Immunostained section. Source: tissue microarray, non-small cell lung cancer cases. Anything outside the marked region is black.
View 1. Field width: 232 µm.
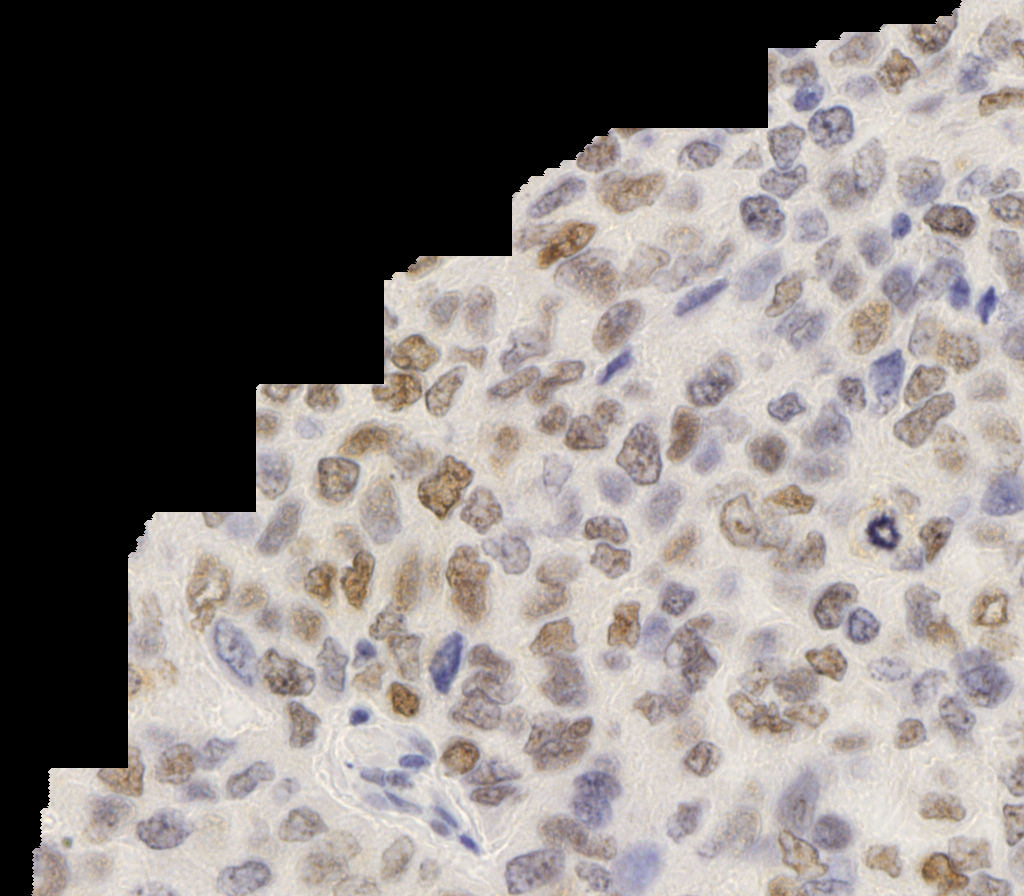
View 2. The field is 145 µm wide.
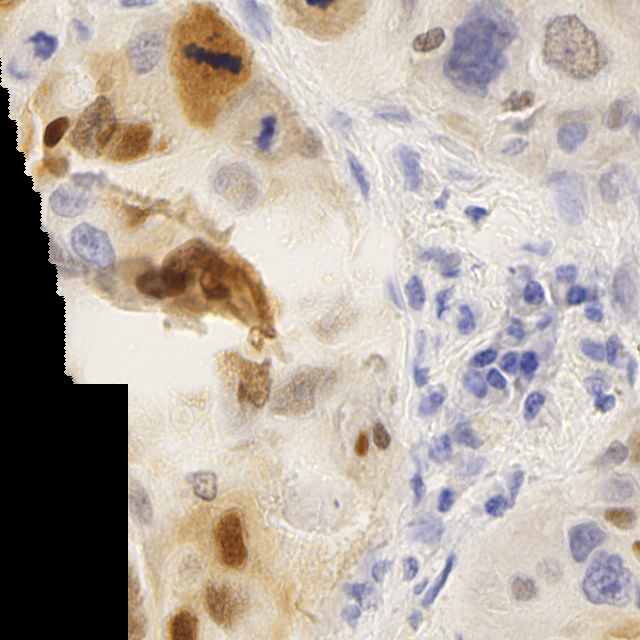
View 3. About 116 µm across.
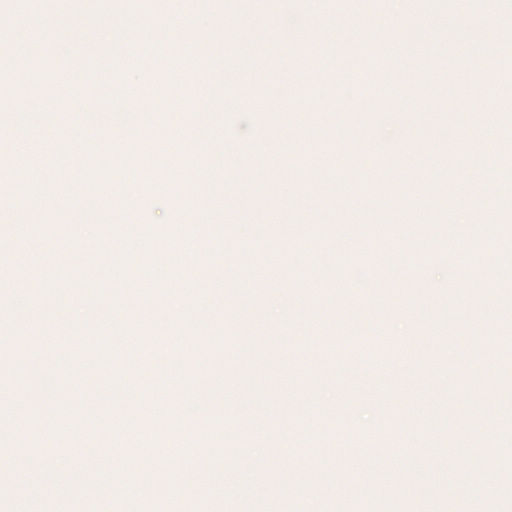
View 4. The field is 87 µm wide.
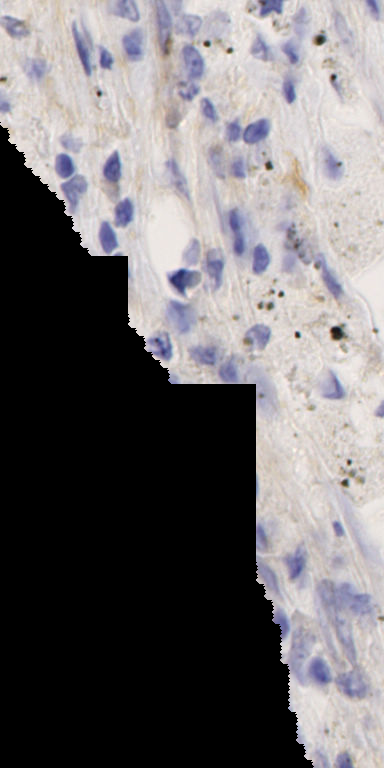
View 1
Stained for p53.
{"tissue": "tumor"}
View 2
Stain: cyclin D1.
{"tissue": "tumor"}
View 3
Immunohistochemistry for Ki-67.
{"tissue": "background"}
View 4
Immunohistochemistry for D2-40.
{"tissue": "stroma"}